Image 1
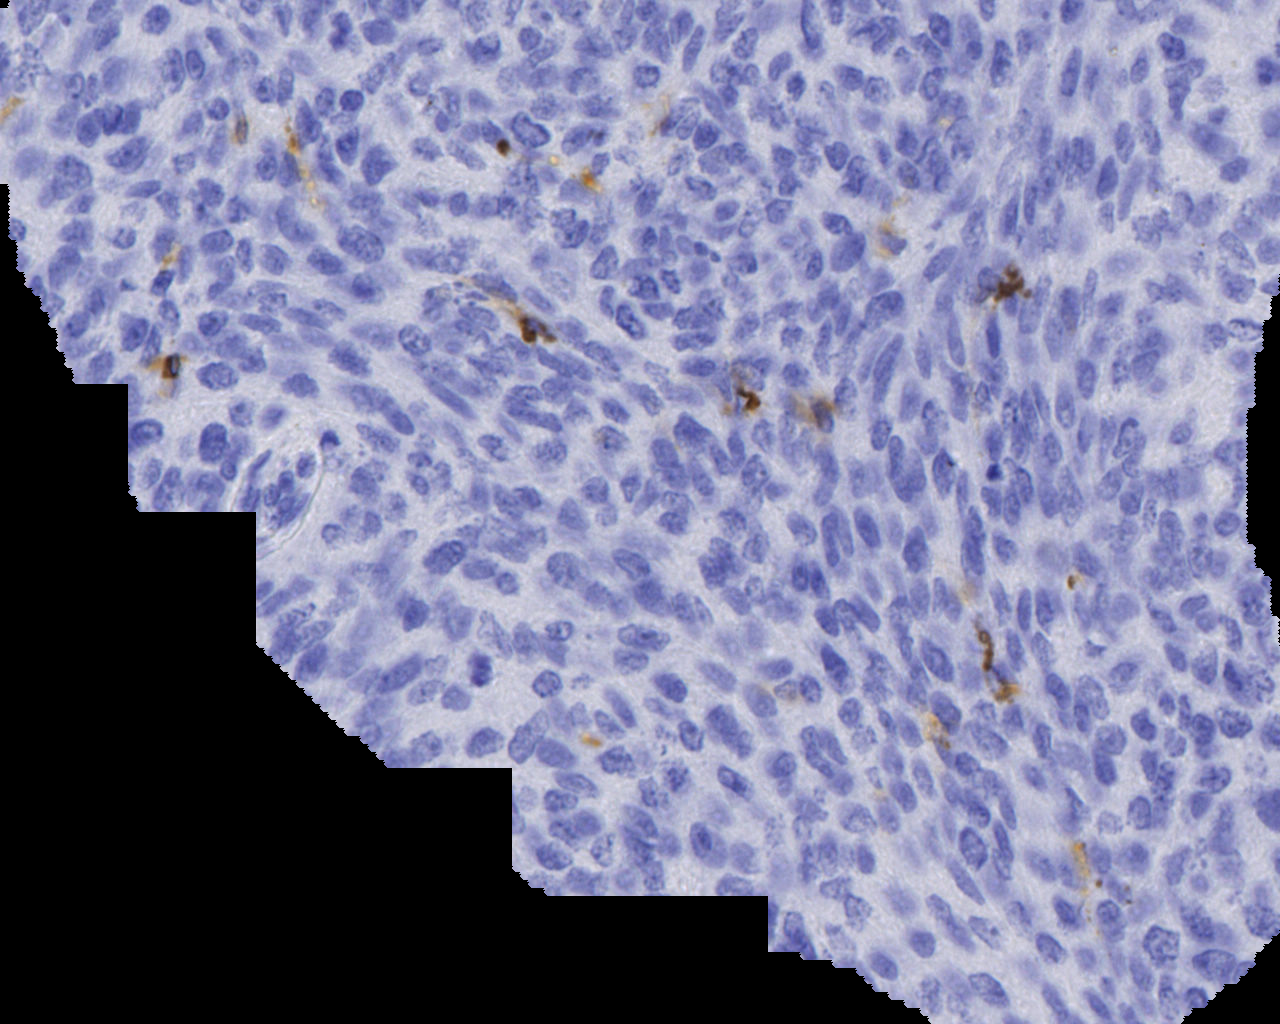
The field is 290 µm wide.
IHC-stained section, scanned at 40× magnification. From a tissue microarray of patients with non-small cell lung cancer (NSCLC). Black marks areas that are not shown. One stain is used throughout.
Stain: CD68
Tissue: tumor
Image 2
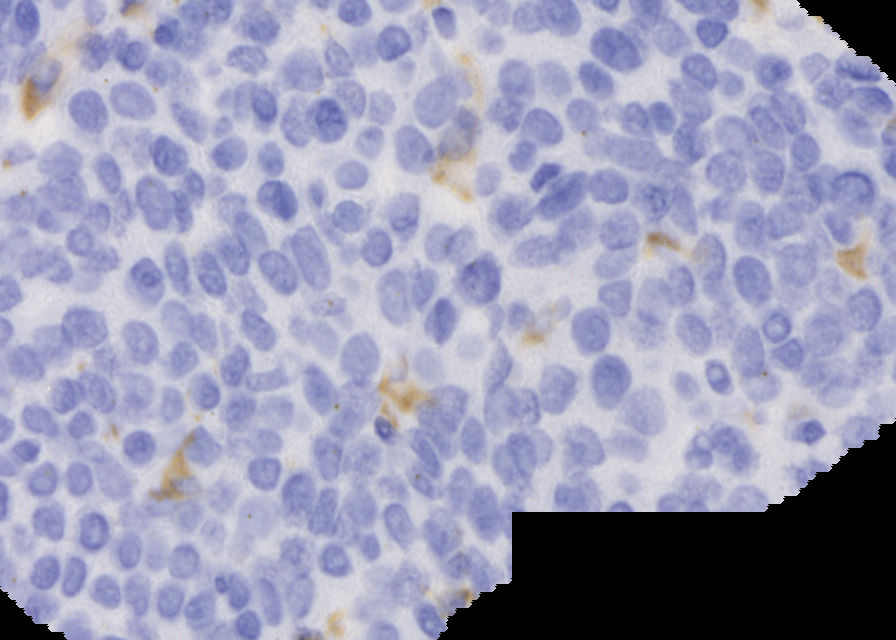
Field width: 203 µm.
Tissue: tumor
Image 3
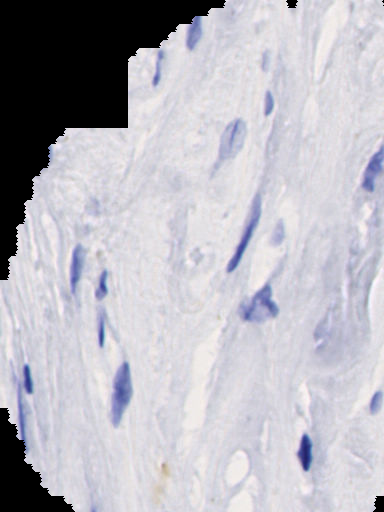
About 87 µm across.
Tissue: stroma